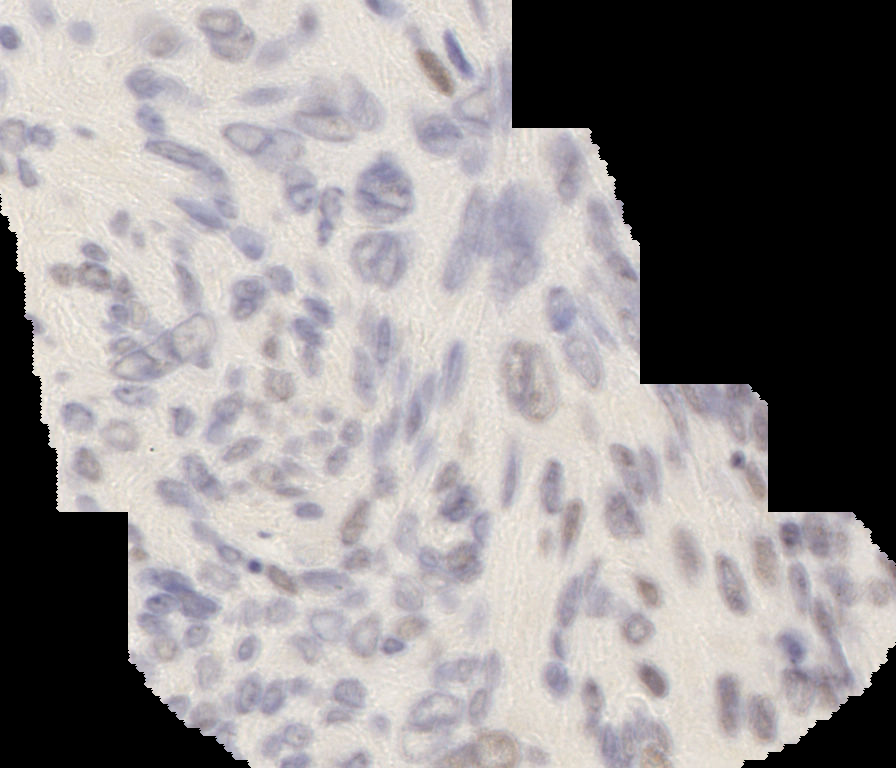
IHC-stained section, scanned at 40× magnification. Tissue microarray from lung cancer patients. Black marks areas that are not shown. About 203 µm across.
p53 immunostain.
Tissue type: tumor.